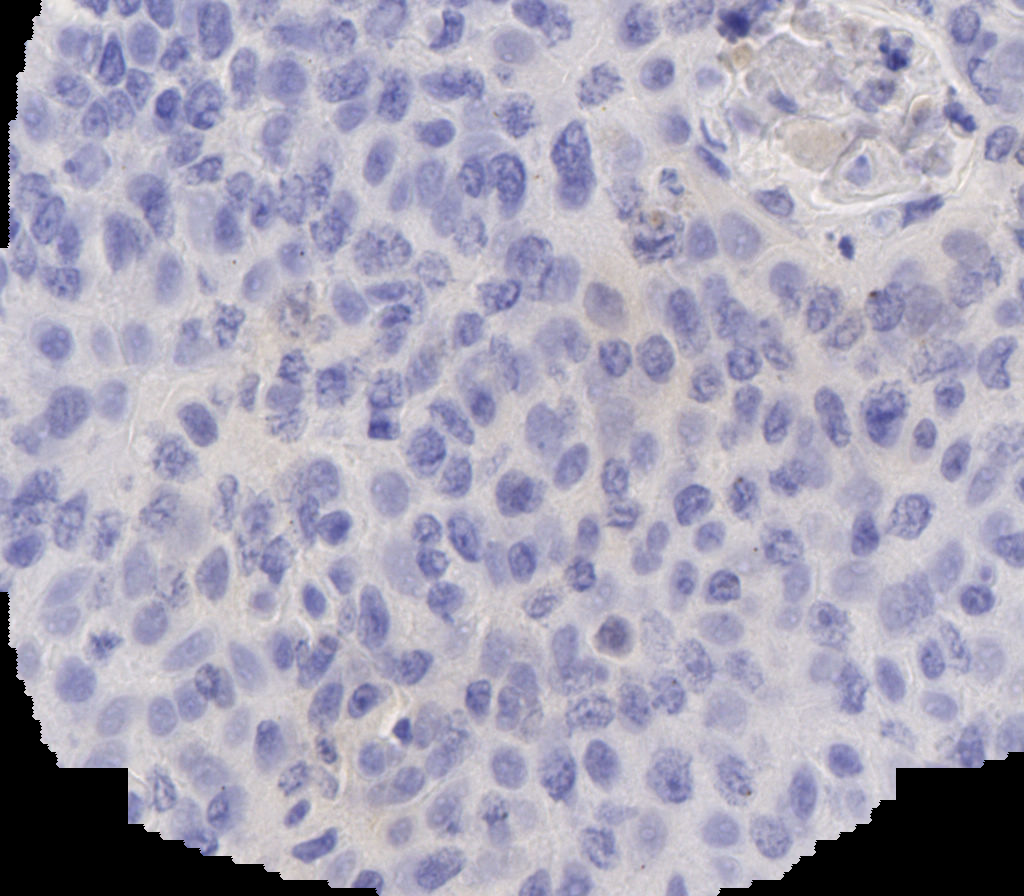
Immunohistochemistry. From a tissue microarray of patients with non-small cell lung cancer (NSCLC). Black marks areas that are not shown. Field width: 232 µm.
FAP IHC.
Tissue type: tumor.